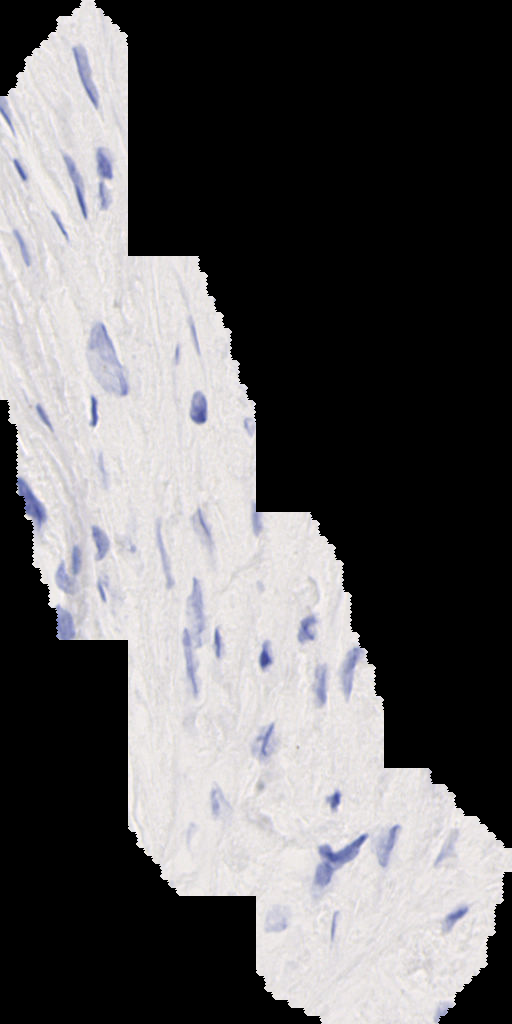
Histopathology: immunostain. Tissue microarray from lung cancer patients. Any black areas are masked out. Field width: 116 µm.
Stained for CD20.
Predominantly stromal tissue.